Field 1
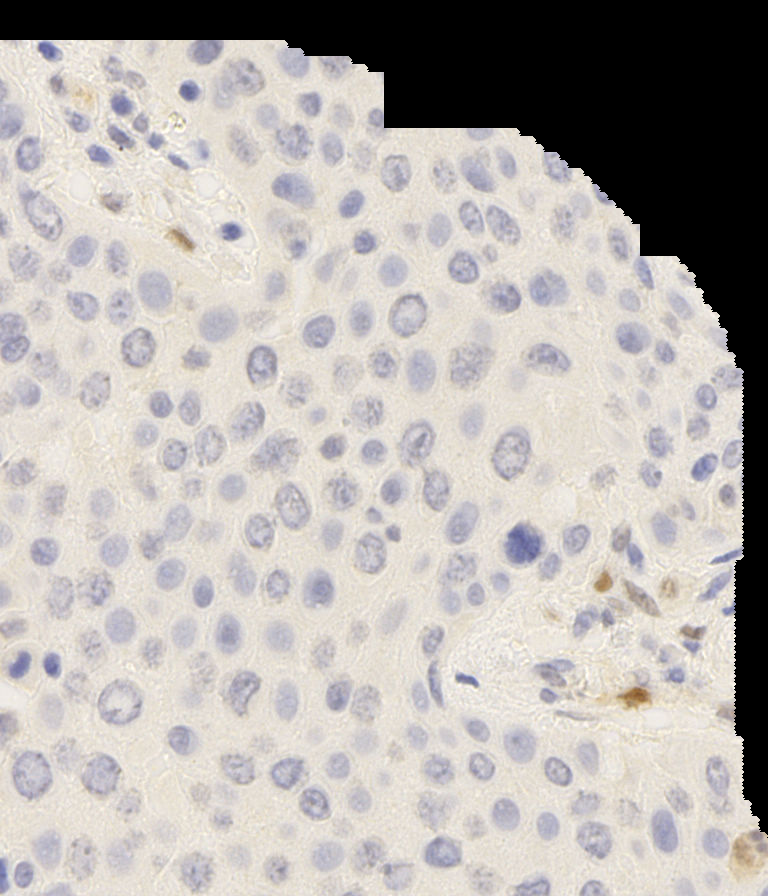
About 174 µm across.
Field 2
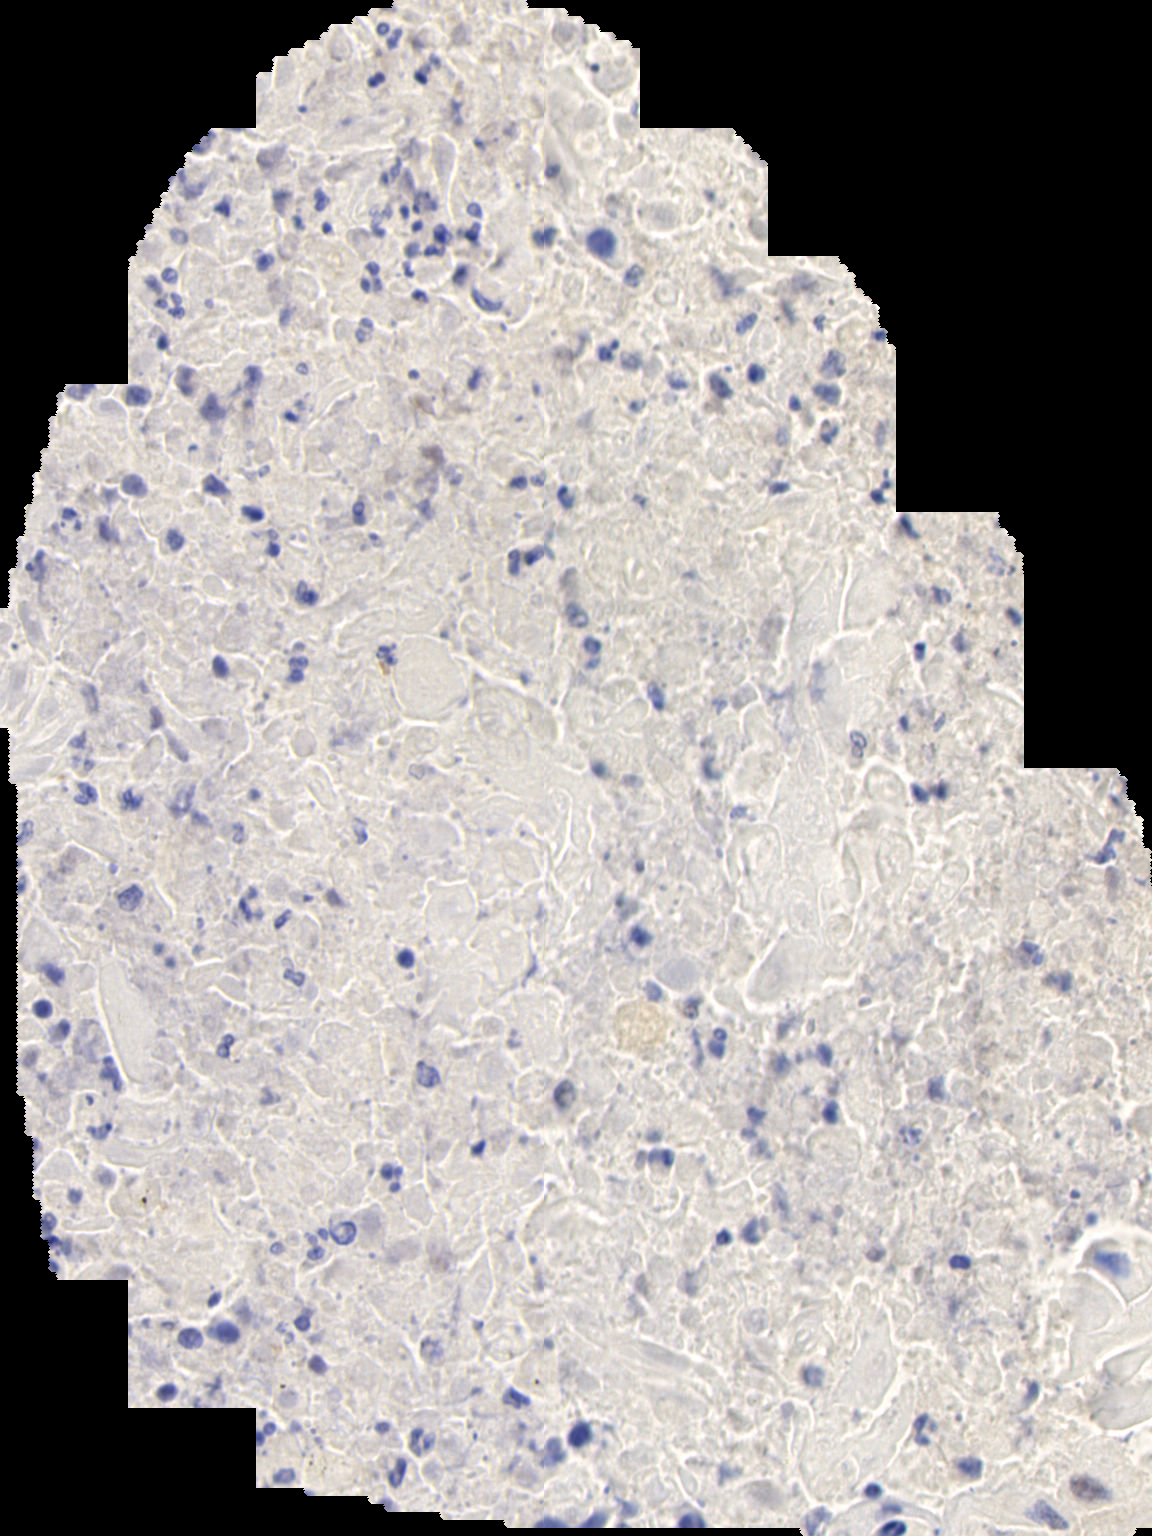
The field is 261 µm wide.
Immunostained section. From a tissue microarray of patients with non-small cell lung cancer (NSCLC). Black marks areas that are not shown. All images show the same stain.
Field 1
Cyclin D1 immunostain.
This field shows tumor cells.
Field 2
The field consists mainly of necrosis.